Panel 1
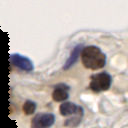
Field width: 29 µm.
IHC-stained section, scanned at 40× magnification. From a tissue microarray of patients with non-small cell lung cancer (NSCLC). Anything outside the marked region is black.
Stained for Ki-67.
Tissue type: alveolar tissue.
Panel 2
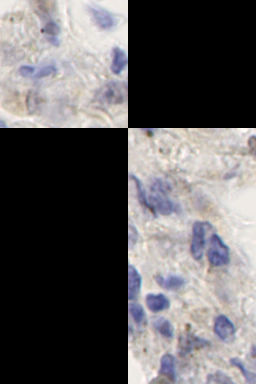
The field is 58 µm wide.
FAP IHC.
The region was marked as alveolar tissue.